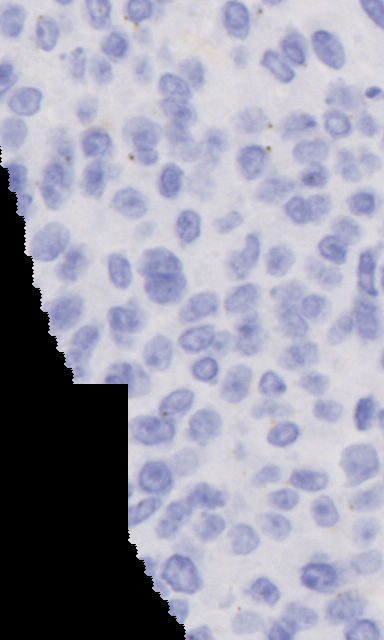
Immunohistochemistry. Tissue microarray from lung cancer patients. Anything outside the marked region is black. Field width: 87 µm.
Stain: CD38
Tissue: tumor